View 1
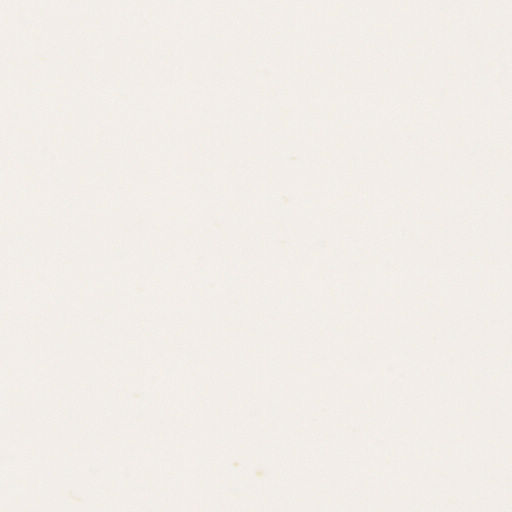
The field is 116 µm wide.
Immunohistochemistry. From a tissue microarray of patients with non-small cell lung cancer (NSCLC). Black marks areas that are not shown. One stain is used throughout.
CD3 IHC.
Labeled "background".
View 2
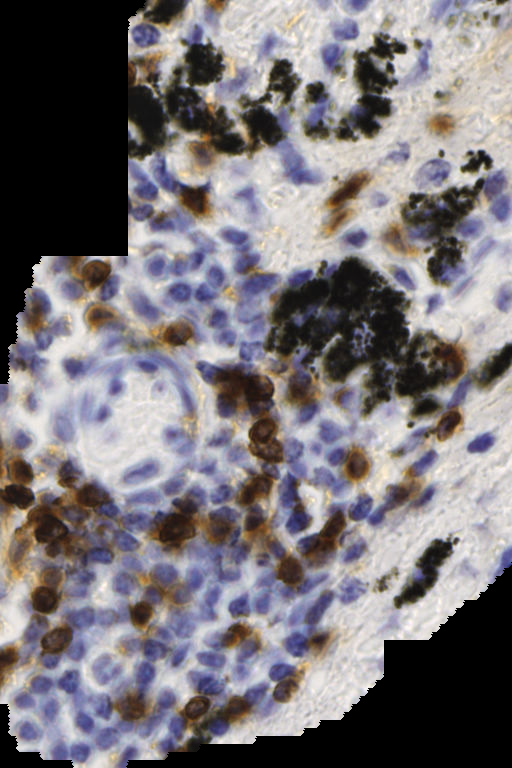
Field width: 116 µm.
The field consists mainly of immune cells.
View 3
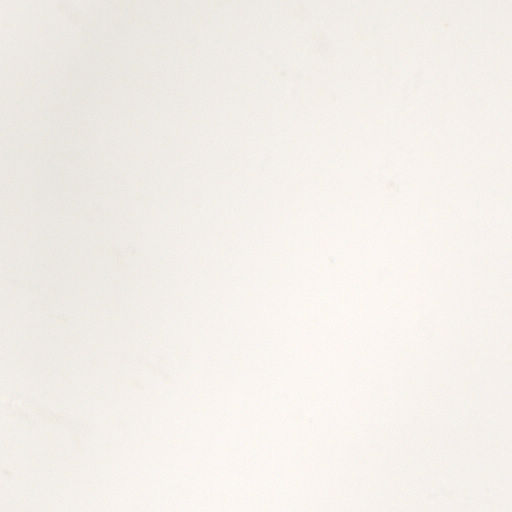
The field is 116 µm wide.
Background.
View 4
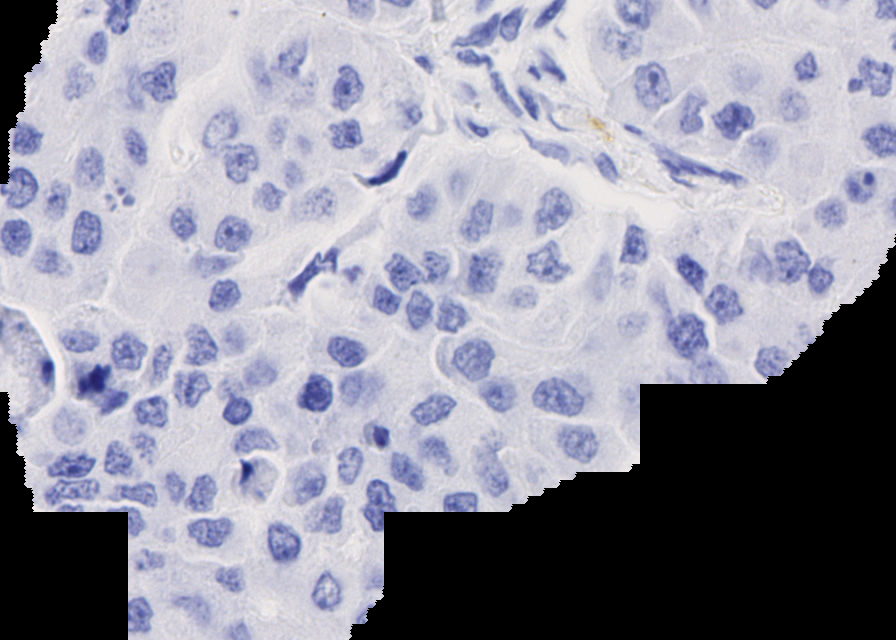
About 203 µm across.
The field consists mainly of tumor cells.